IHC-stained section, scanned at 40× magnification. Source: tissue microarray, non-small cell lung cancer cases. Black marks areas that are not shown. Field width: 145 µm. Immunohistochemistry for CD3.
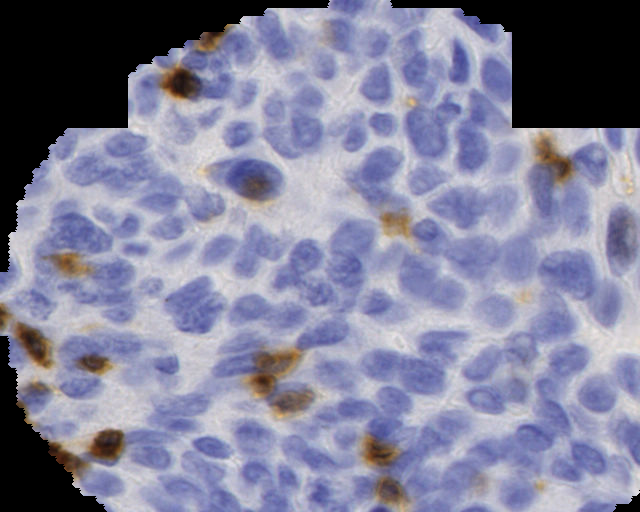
Tissue: tumor